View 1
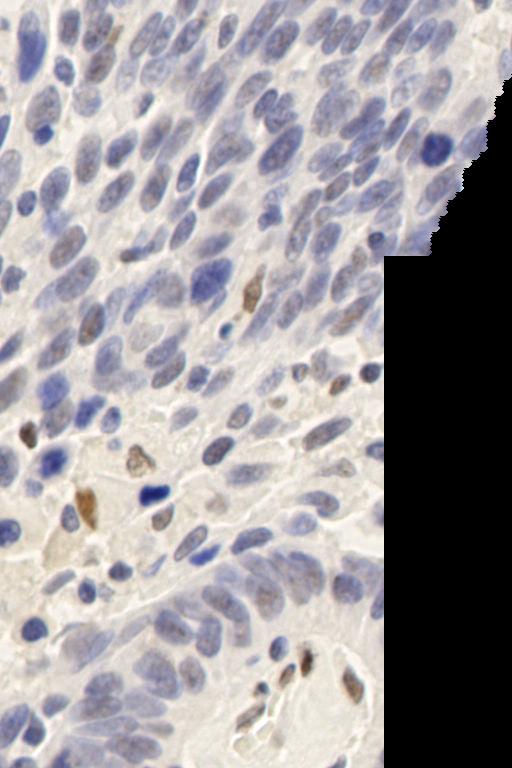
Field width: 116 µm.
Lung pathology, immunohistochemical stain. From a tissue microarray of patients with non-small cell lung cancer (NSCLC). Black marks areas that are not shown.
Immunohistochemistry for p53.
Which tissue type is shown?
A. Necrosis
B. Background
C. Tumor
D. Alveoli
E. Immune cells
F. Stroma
C. Tumor
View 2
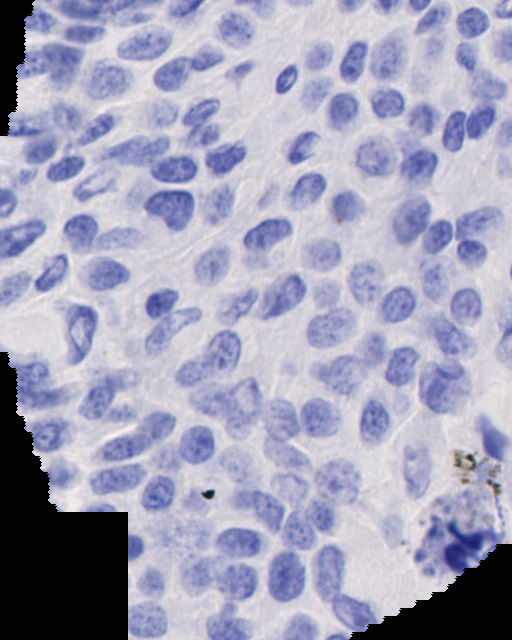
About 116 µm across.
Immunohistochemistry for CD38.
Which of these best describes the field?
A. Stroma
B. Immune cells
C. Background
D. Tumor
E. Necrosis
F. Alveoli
D. Tumor